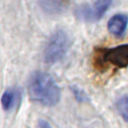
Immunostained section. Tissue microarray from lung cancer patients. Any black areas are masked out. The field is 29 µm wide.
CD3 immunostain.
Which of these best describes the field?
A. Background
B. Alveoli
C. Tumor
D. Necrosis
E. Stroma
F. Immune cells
B. Alveoli